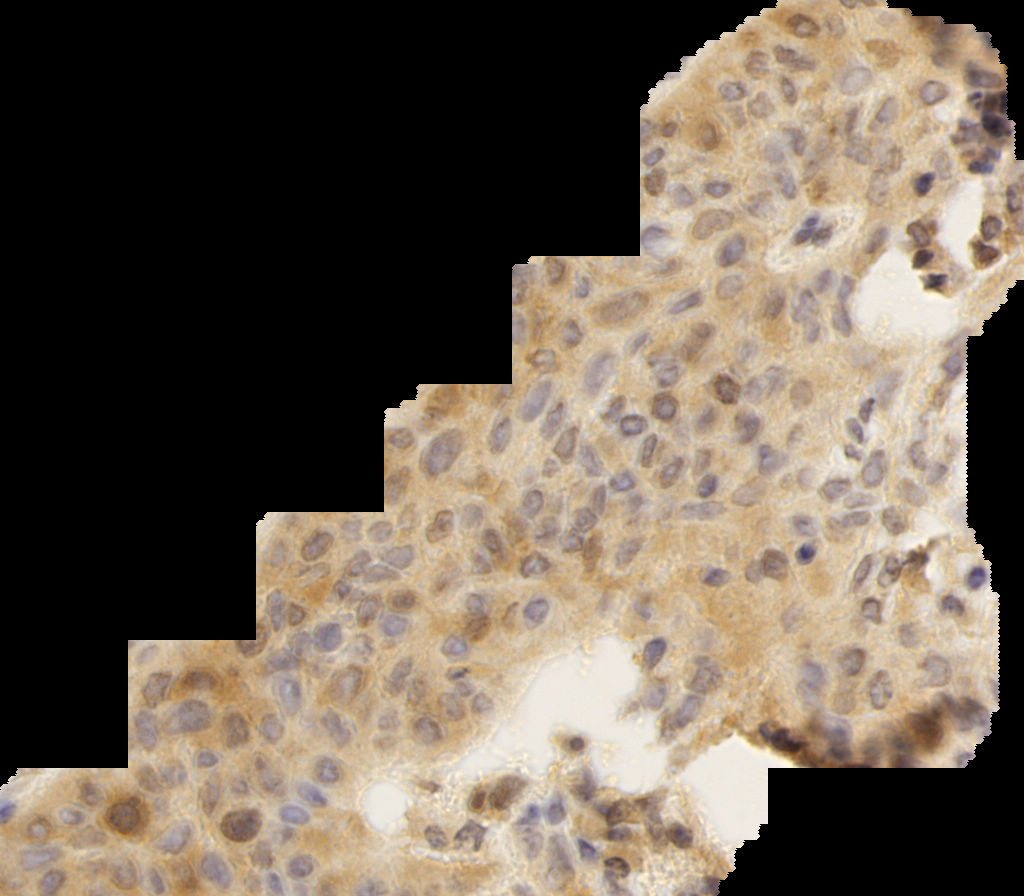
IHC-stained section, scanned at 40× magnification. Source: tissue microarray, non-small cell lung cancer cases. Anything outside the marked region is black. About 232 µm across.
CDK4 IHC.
Predominantly tumor cells.